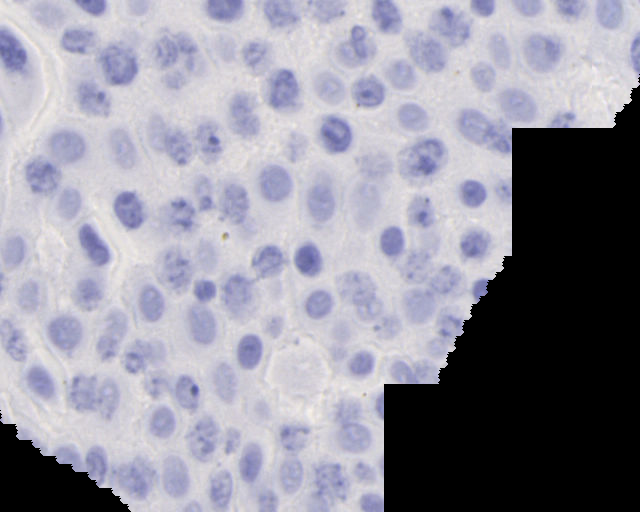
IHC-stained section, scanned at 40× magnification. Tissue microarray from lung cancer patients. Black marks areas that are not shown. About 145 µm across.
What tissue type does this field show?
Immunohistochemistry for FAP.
Tumor.